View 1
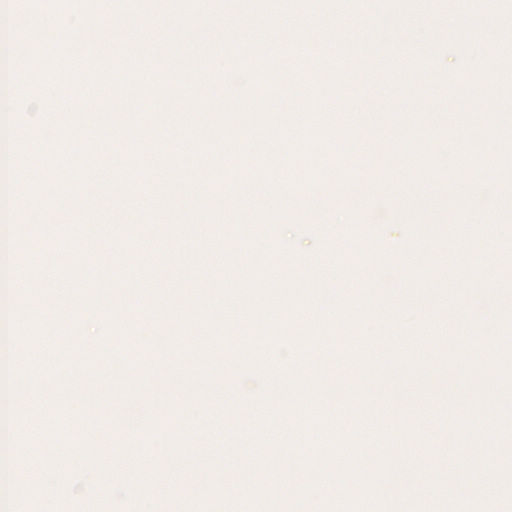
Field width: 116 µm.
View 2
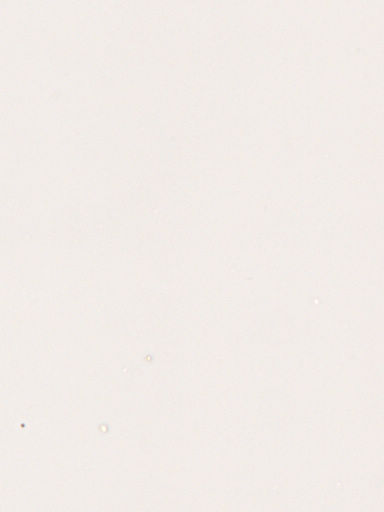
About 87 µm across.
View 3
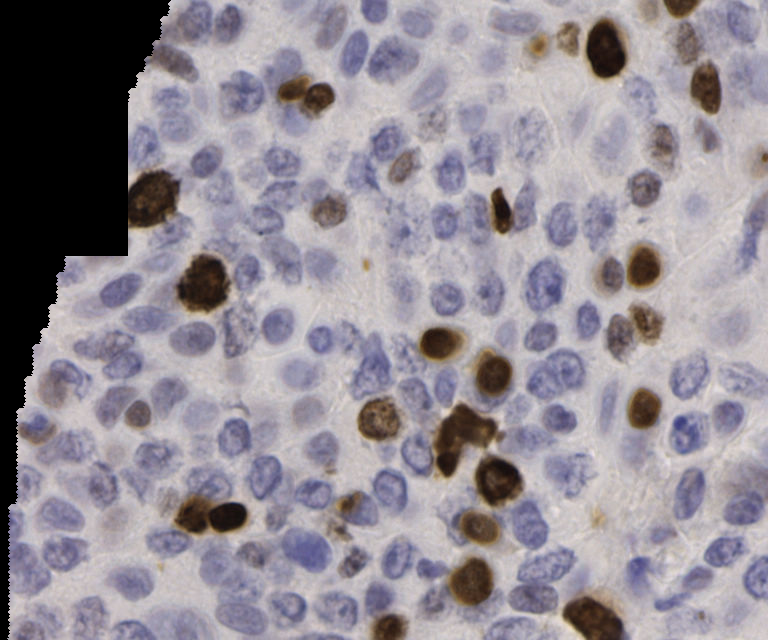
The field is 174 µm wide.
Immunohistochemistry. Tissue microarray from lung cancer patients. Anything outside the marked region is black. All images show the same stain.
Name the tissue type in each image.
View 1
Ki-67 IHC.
Background.
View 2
Background.
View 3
Tumor cells.